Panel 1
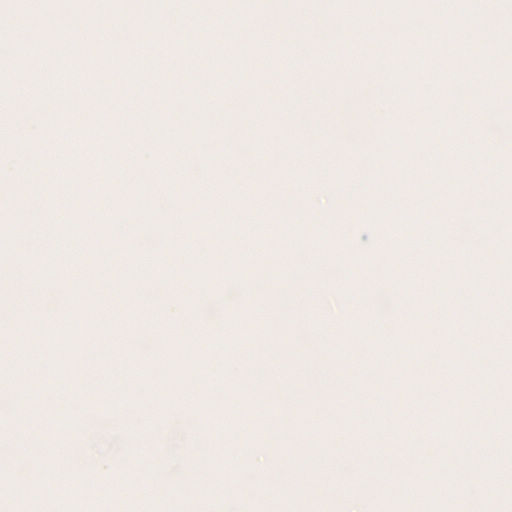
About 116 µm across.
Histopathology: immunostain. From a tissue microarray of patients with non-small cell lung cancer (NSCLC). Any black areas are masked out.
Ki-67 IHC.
{"tissue": "background"}
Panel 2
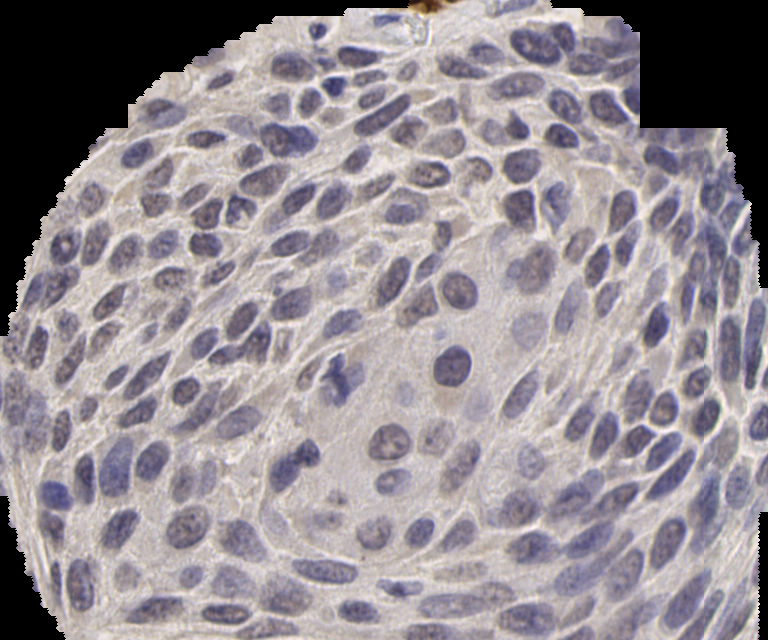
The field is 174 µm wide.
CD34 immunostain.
{"tissue": "tumor"}